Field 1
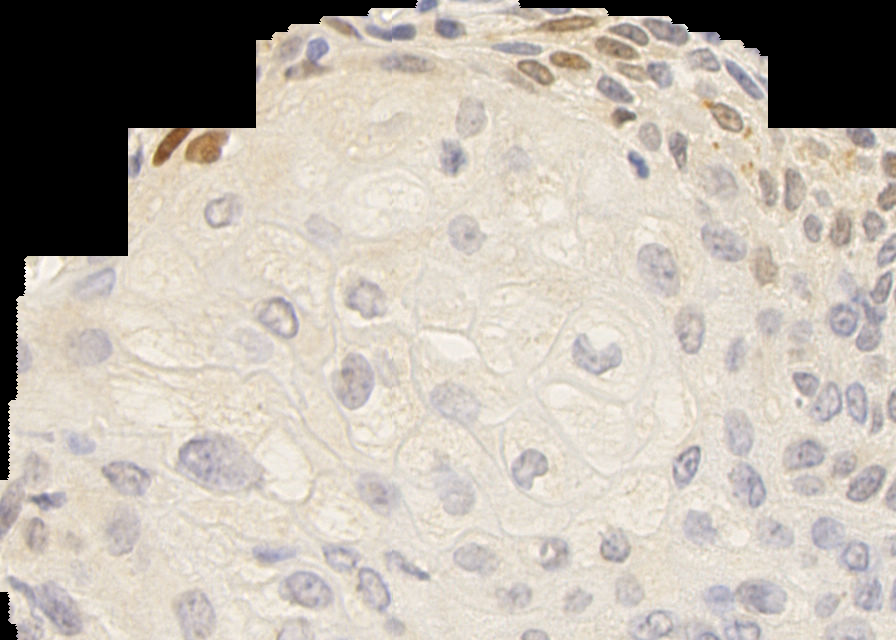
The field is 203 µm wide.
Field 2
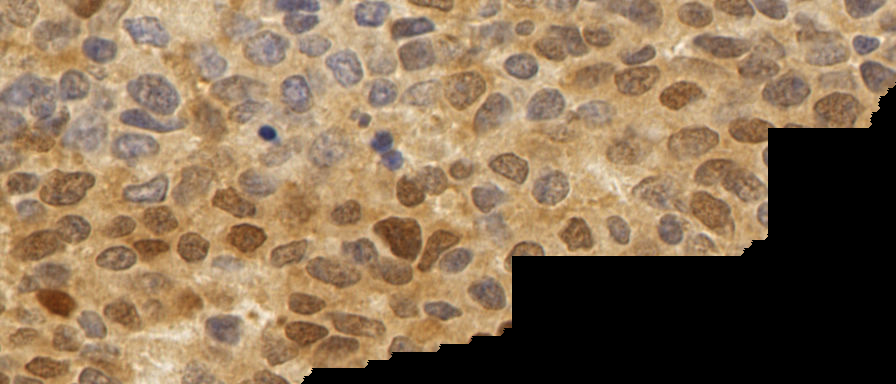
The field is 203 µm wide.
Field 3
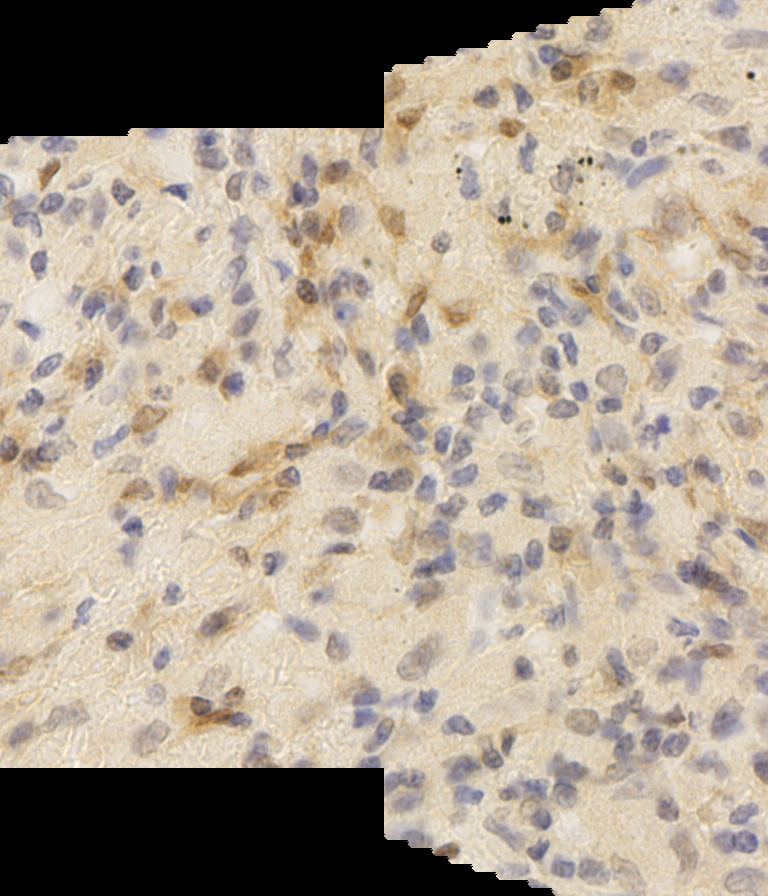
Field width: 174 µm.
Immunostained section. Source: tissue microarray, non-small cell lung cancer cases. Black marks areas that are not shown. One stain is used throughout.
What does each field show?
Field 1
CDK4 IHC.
Tumor.
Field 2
Tumor.
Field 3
Stroma.